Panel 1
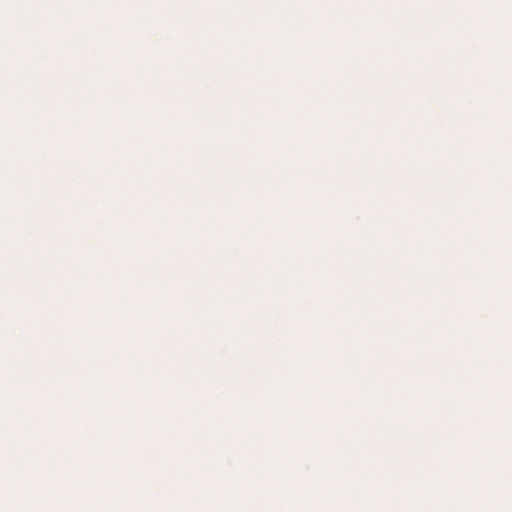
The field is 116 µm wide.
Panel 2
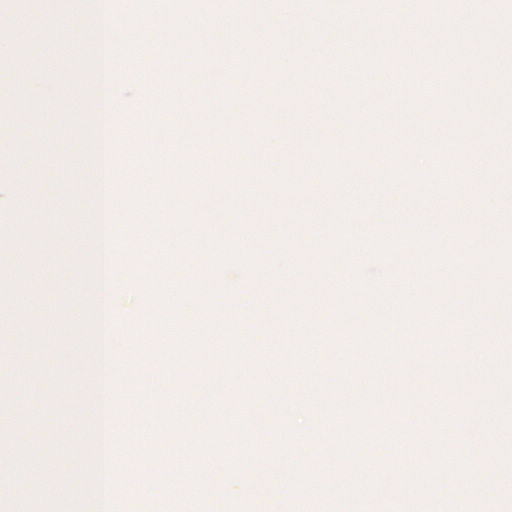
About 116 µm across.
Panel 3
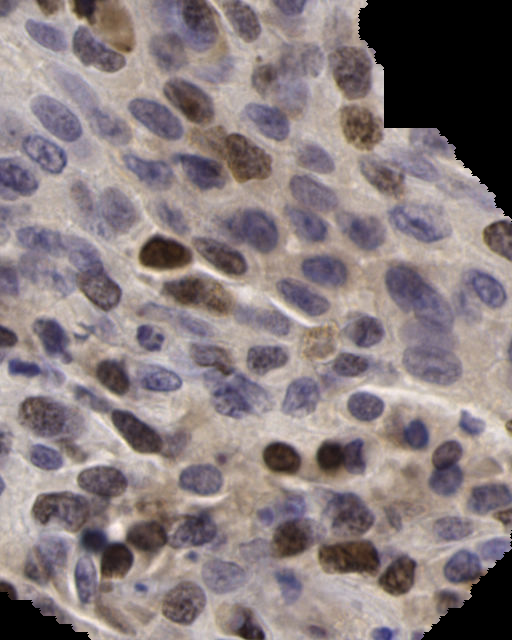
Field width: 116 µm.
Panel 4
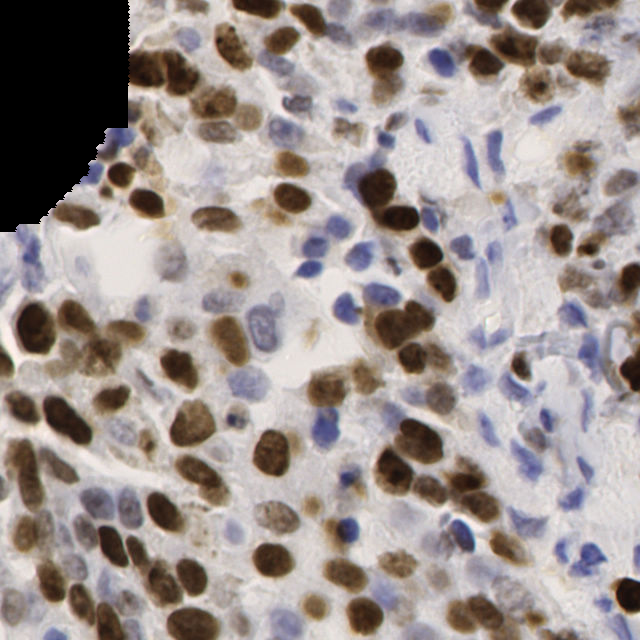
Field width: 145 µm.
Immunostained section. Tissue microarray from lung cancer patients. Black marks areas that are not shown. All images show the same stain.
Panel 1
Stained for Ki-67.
Tissue type: background.
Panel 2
Labeled "background".
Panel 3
Predominantly tumor cells.
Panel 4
This field shows tumor cells.